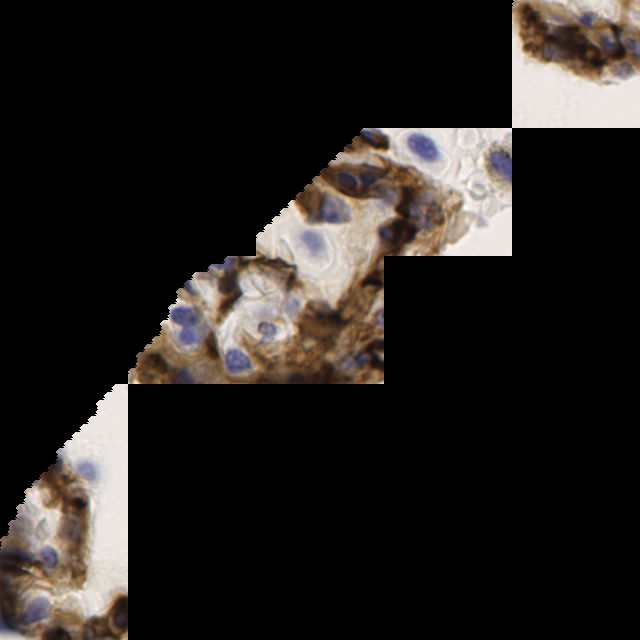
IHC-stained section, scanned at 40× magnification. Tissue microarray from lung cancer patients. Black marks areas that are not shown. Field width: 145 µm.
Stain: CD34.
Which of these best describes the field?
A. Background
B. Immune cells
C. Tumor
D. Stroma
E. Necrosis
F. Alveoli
F. Alveoli